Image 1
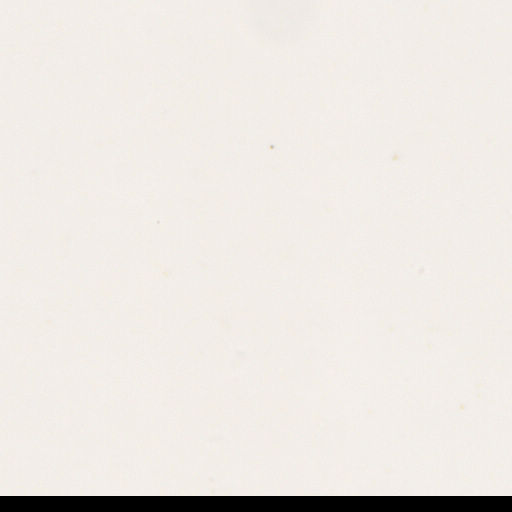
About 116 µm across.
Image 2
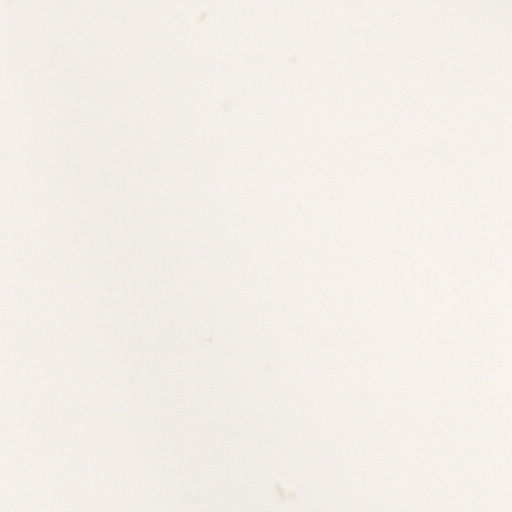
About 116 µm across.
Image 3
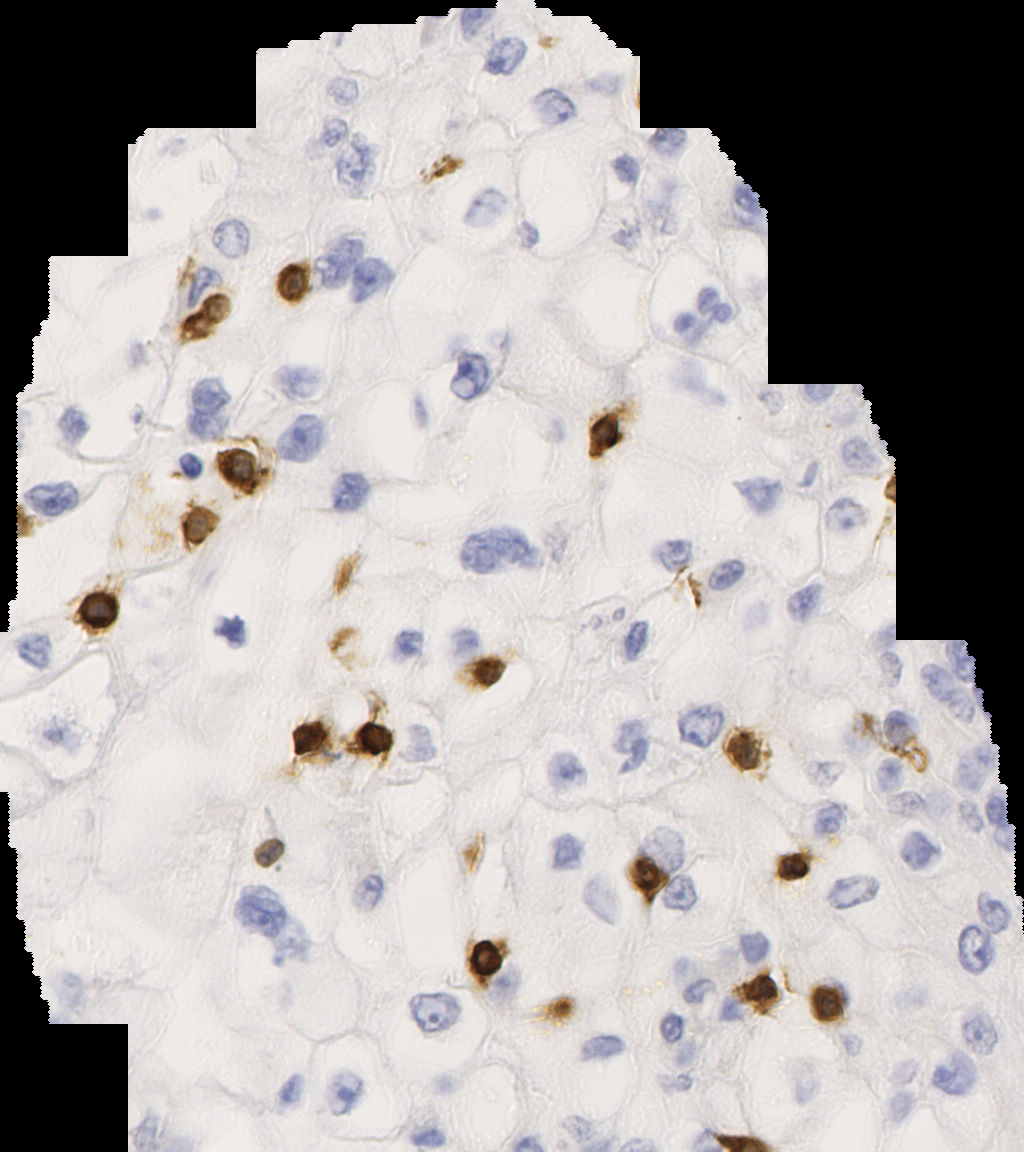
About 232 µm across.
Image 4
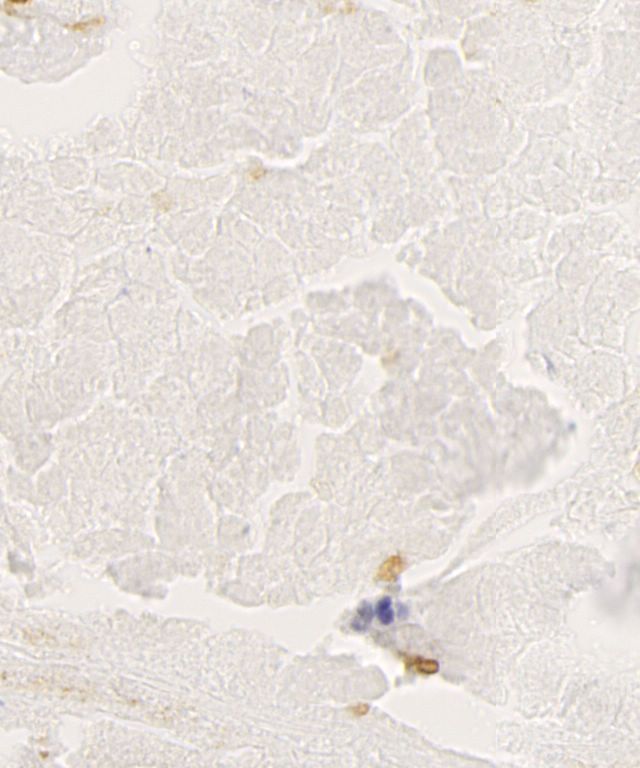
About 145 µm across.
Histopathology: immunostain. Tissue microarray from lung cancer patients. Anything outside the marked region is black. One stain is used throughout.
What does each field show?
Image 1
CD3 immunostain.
Background.
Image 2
Background.
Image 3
Tumor tissue.
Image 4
Necrotic tissue.